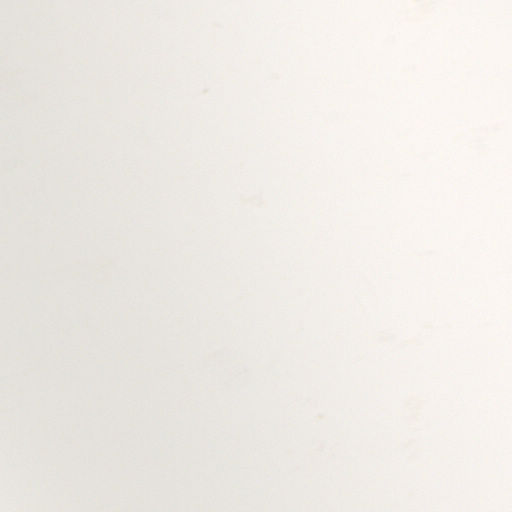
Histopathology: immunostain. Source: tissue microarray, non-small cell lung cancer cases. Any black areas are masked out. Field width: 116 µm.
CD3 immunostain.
Background.